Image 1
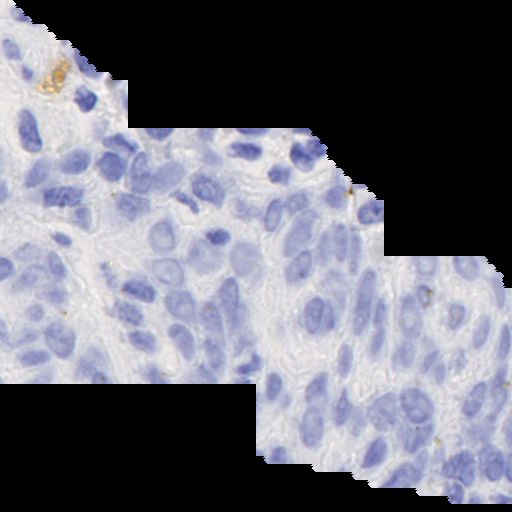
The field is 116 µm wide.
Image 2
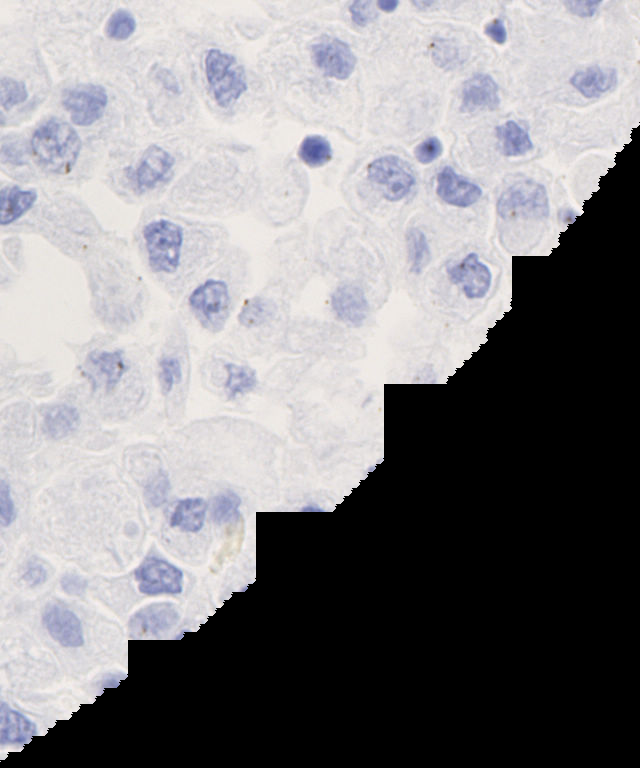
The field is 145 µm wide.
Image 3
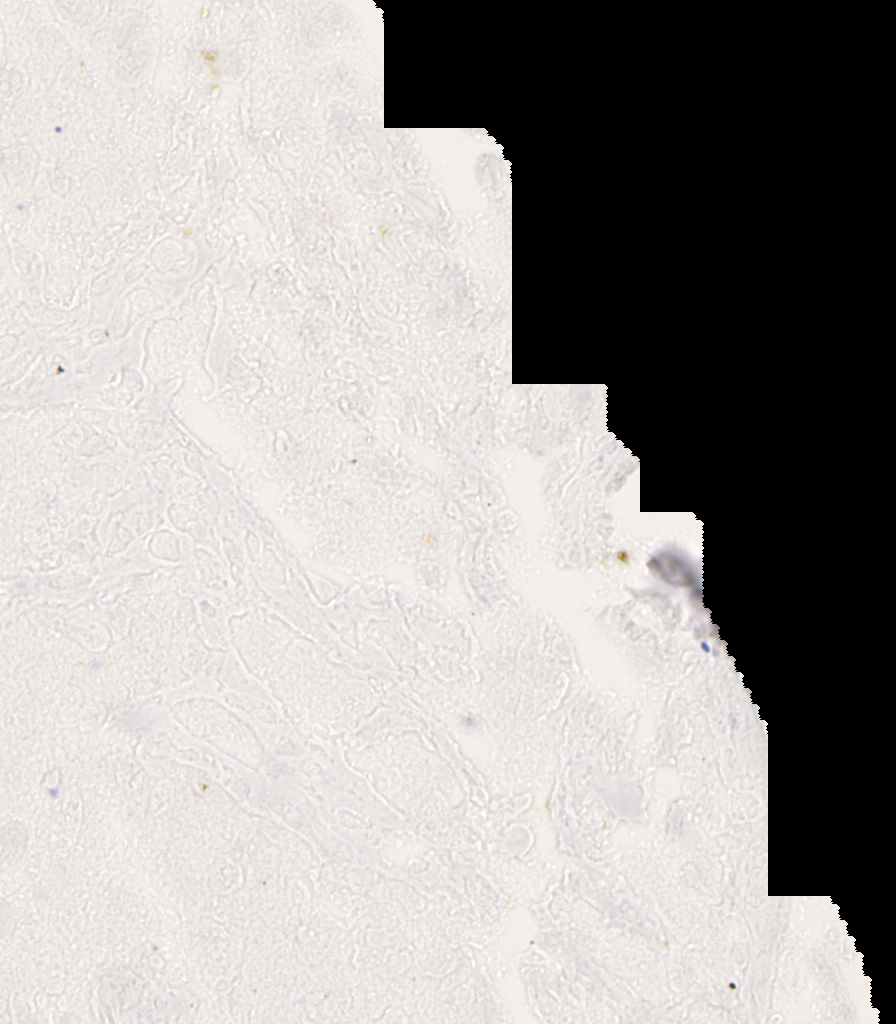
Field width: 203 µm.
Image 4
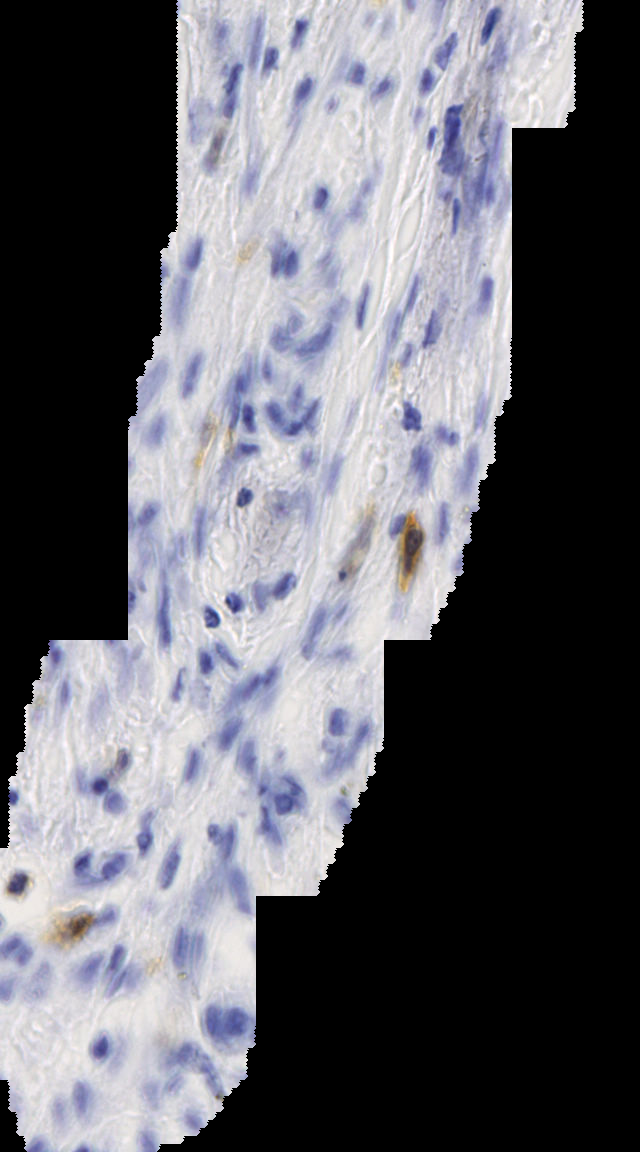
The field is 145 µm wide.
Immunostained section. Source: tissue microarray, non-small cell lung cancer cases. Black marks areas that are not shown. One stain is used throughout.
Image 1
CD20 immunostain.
The region was marked as tumor cells.
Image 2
The field consists mainly of tumor cells.
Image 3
Tissue type: necrosis.
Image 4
This field shows stromal tissue.